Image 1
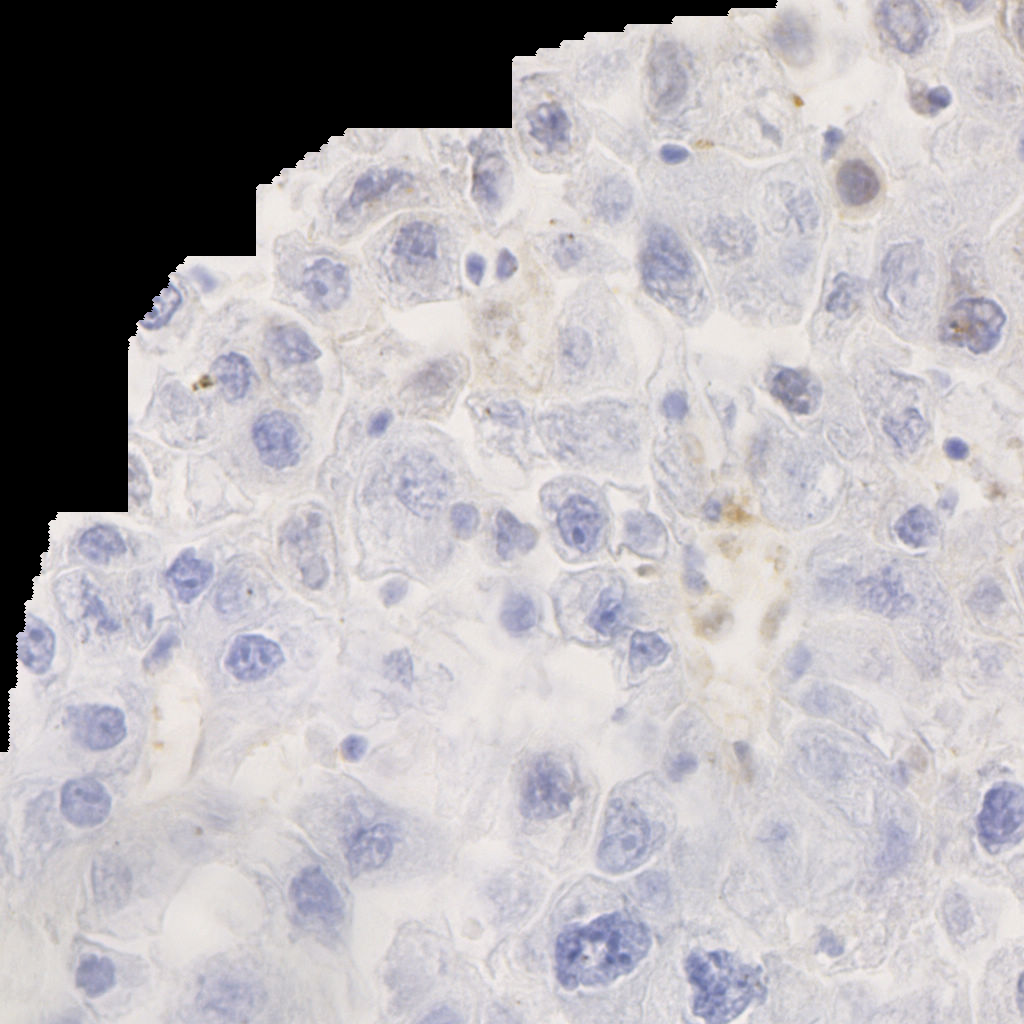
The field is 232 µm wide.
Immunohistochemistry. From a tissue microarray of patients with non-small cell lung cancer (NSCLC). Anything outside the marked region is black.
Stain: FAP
Tissue: tumor
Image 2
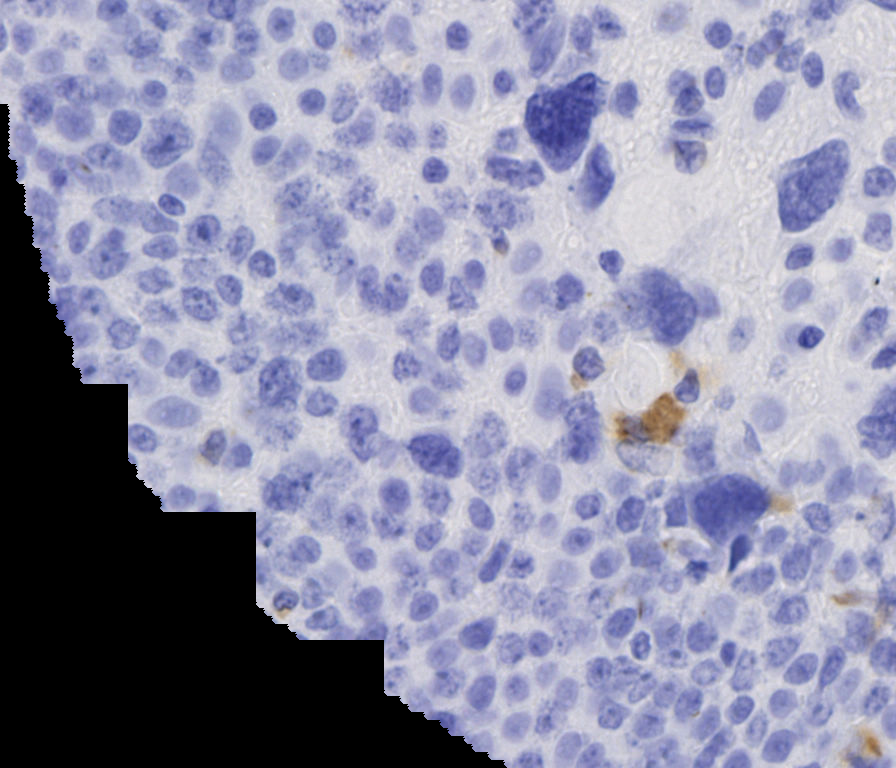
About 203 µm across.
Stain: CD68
Tissue: tumor